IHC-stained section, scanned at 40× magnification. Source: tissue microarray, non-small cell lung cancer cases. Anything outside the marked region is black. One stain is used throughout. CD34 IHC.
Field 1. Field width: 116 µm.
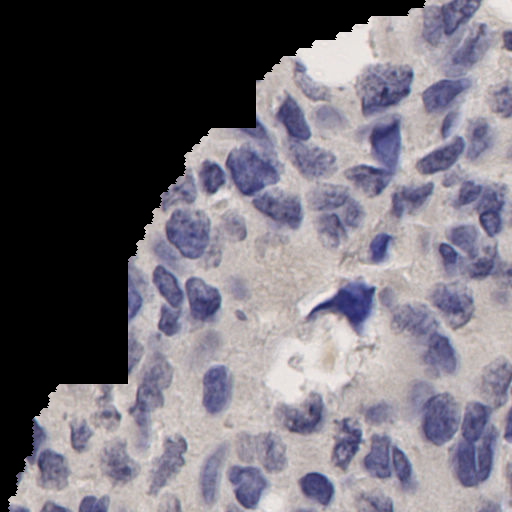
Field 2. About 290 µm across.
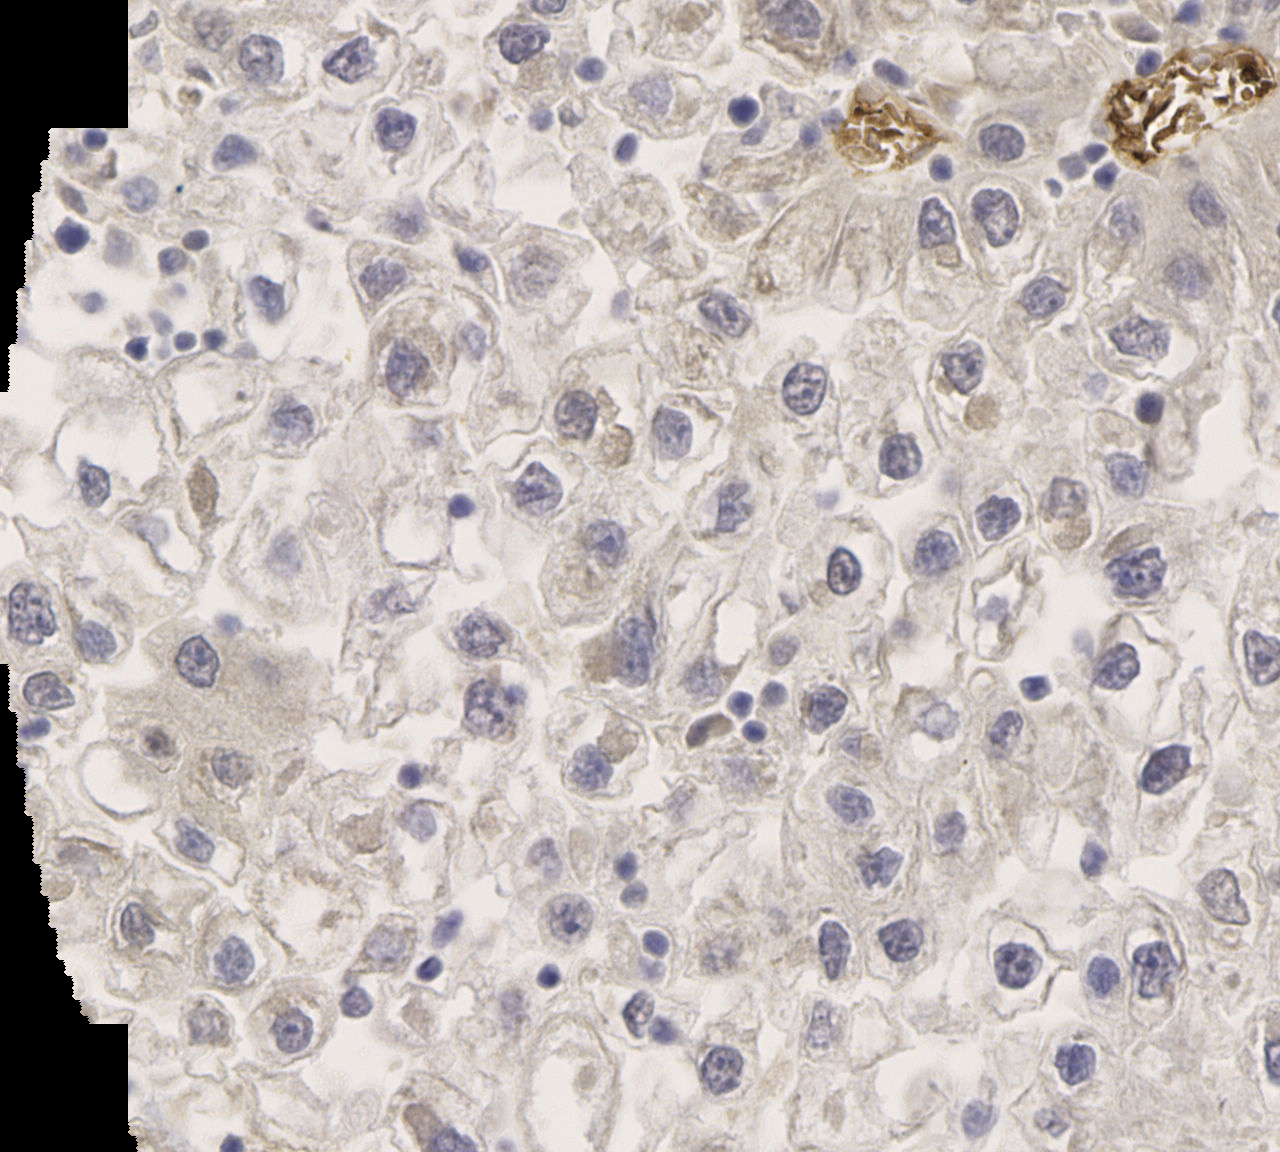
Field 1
Tumor cells.
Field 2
The field consists mainly of tumor cells.